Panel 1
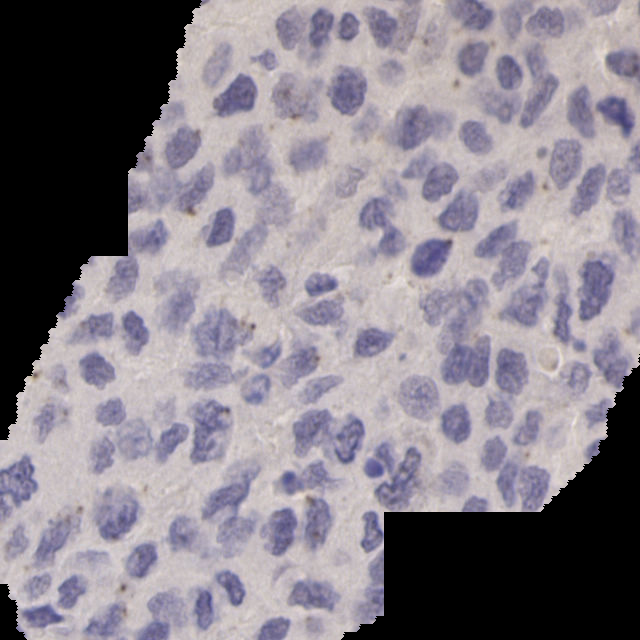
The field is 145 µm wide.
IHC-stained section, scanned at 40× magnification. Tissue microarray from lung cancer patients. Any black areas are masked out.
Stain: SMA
Tissue: tumor
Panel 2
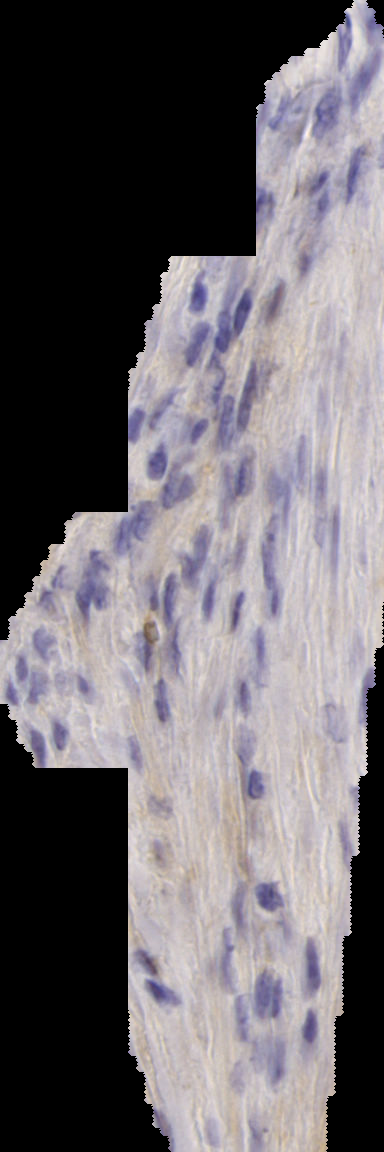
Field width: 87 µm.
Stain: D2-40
Tissue: stroma